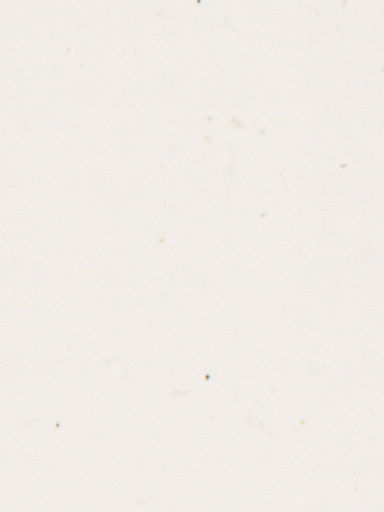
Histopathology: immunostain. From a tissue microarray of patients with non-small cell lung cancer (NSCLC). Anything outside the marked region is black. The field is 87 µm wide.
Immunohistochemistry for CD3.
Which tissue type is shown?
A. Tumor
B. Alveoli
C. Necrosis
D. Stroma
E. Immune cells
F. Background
F. Background